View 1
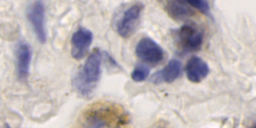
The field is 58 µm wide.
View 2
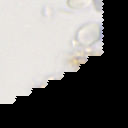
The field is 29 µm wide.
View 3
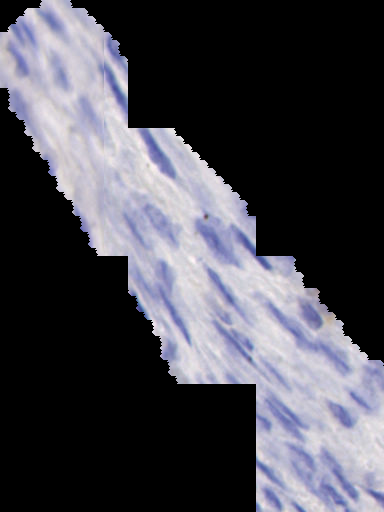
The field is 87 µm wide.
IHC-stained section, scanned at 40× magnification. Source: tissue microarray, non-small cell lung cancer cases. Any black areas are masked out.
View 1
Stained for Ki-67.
This field shows alveoli.
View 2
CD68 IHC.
This field shows alveoli.
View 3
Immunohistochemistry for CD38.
The region was marked as stromal tissue.